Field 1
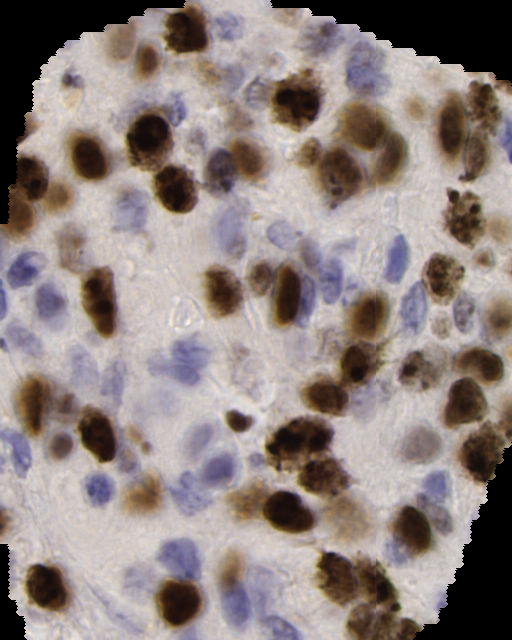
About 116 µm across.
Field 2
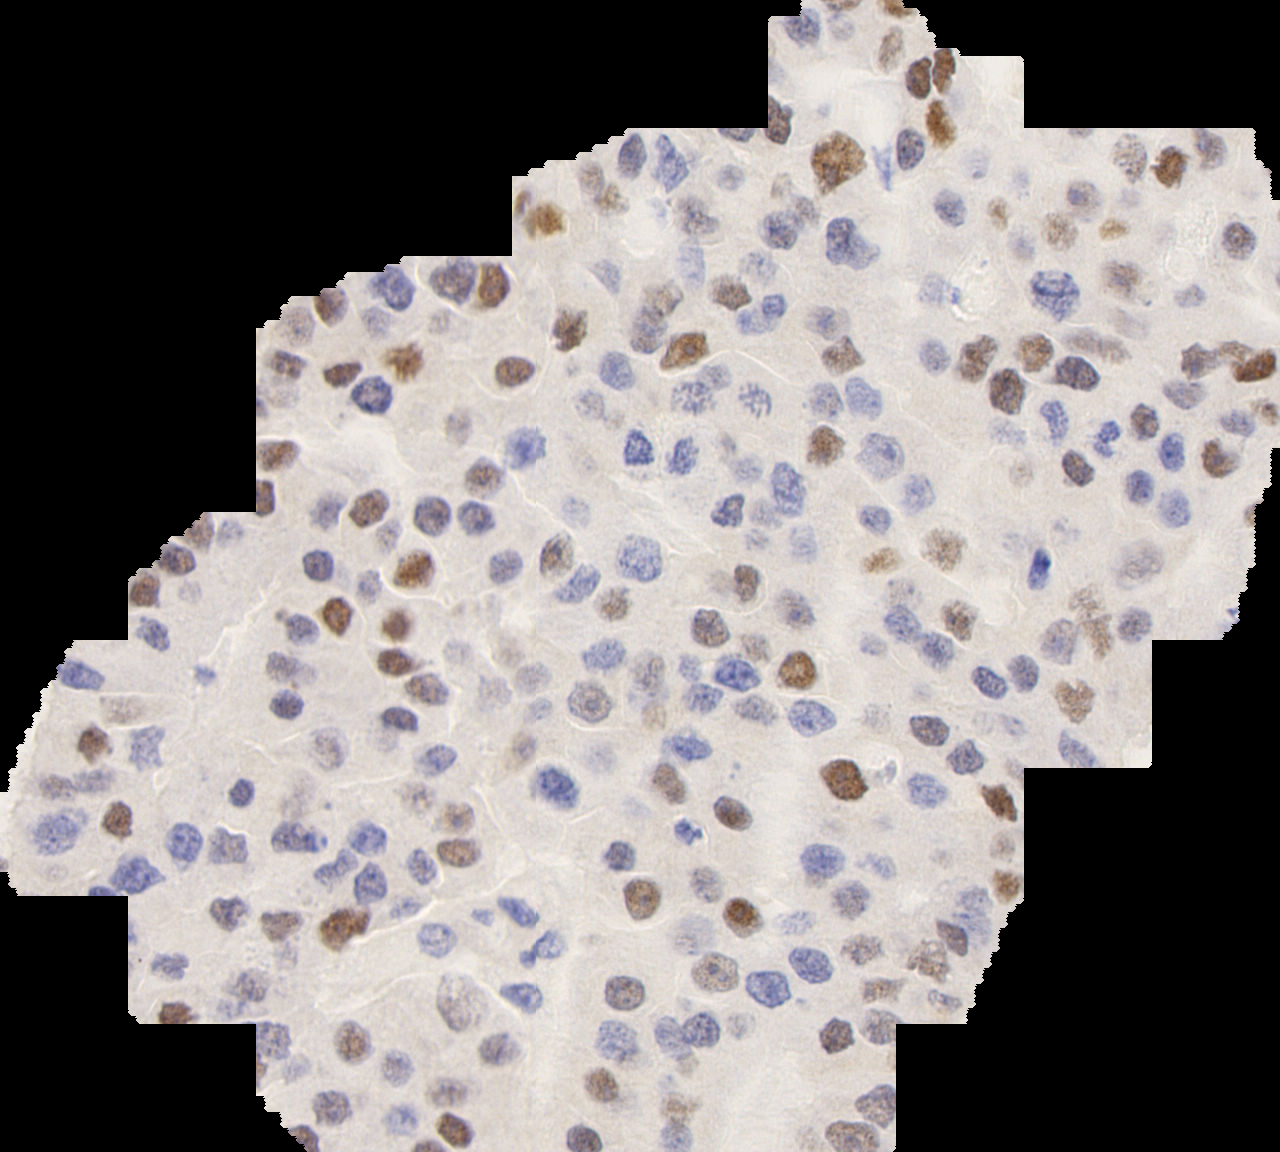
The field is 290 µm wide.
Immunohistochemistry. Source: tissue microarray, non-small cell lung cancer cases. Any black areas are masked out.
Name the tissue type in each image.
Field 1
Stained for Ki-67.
Tumor tissue.
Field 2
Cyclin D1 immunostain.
Tumor tissue.